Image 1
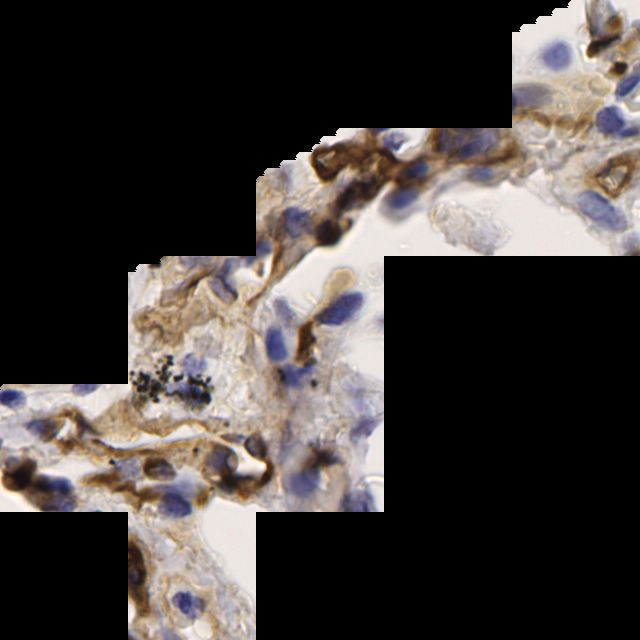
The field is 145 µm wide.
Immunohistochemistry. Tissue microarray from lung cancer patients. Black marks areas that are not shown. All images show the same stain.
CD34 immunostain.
The region was marked as alveolar tissue.
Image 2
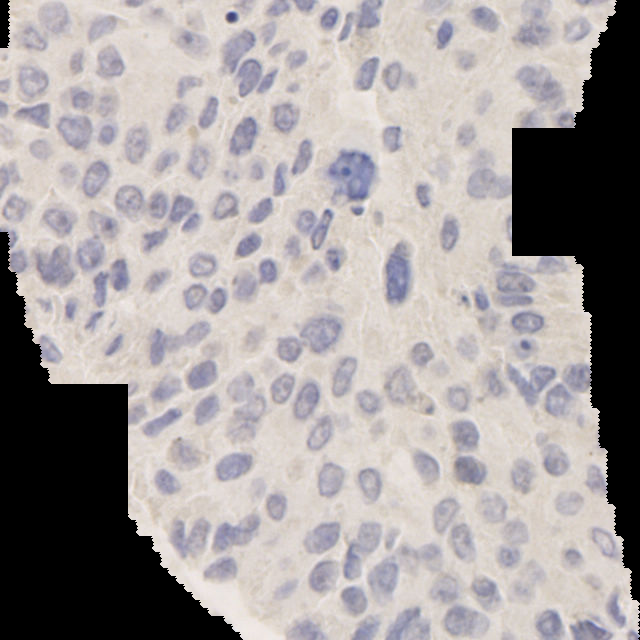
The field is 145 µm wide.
Tissue type: tumor tissue.
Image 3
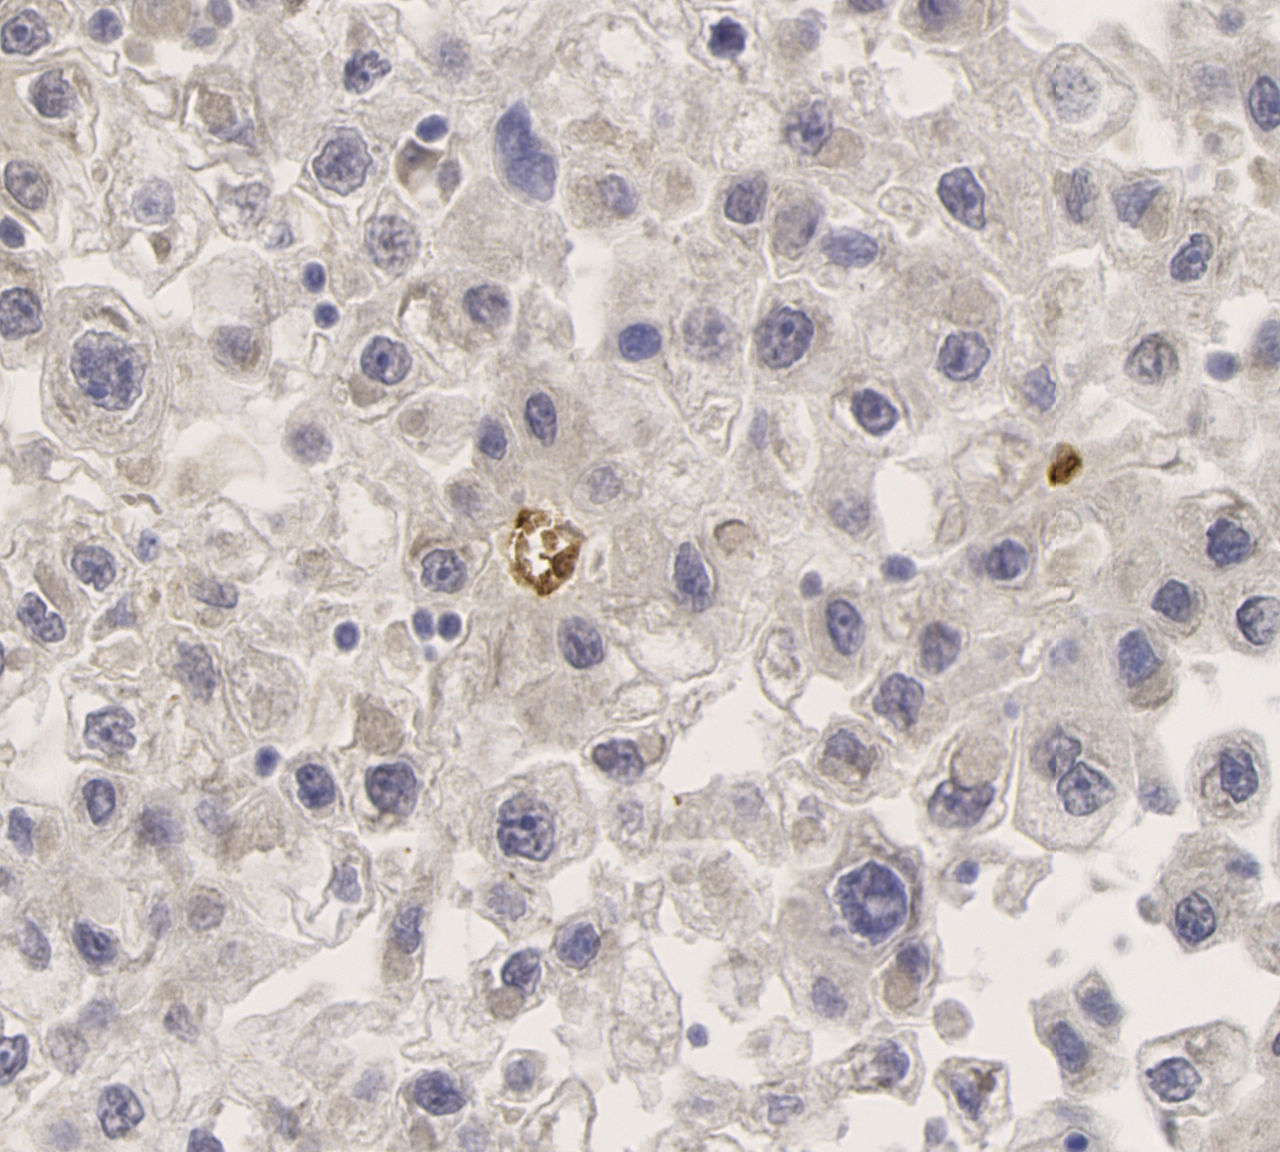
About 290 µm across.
The field consists mainly of tumor tissue.
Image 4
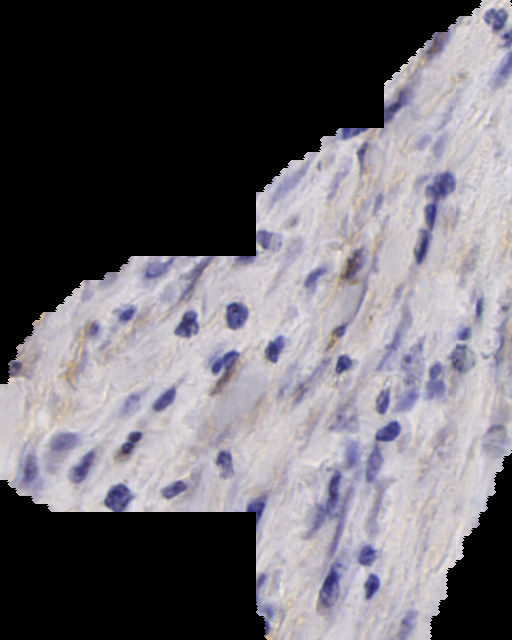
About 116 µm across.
Stroma.